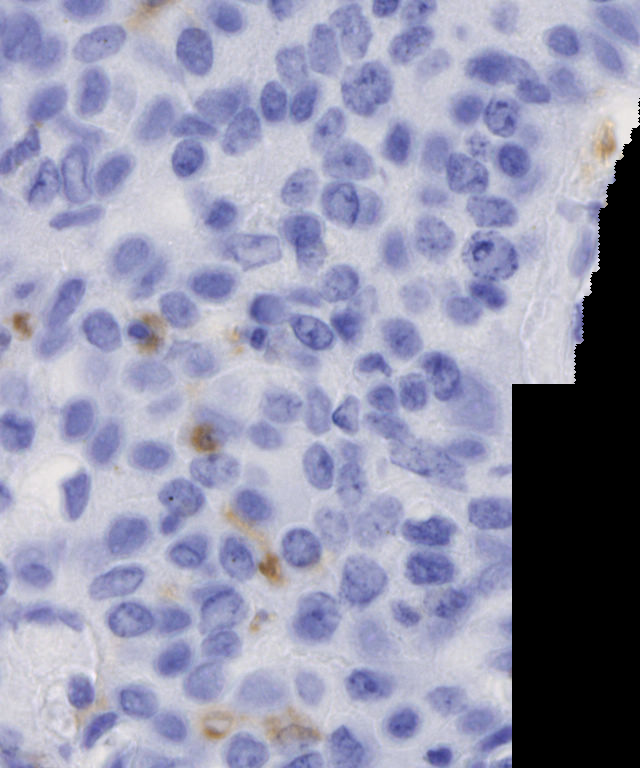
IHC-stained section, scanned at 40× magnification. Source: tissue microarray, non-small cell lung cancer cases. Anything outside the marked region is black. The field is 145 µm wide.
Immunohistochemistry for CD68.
Tumor tissue.